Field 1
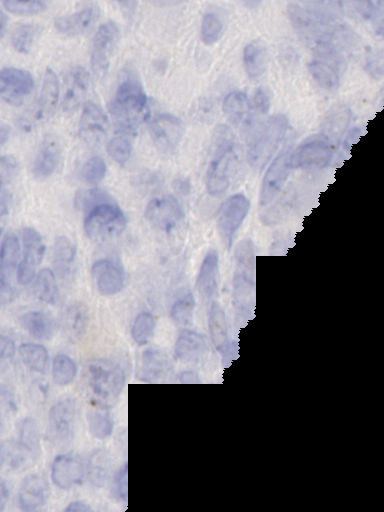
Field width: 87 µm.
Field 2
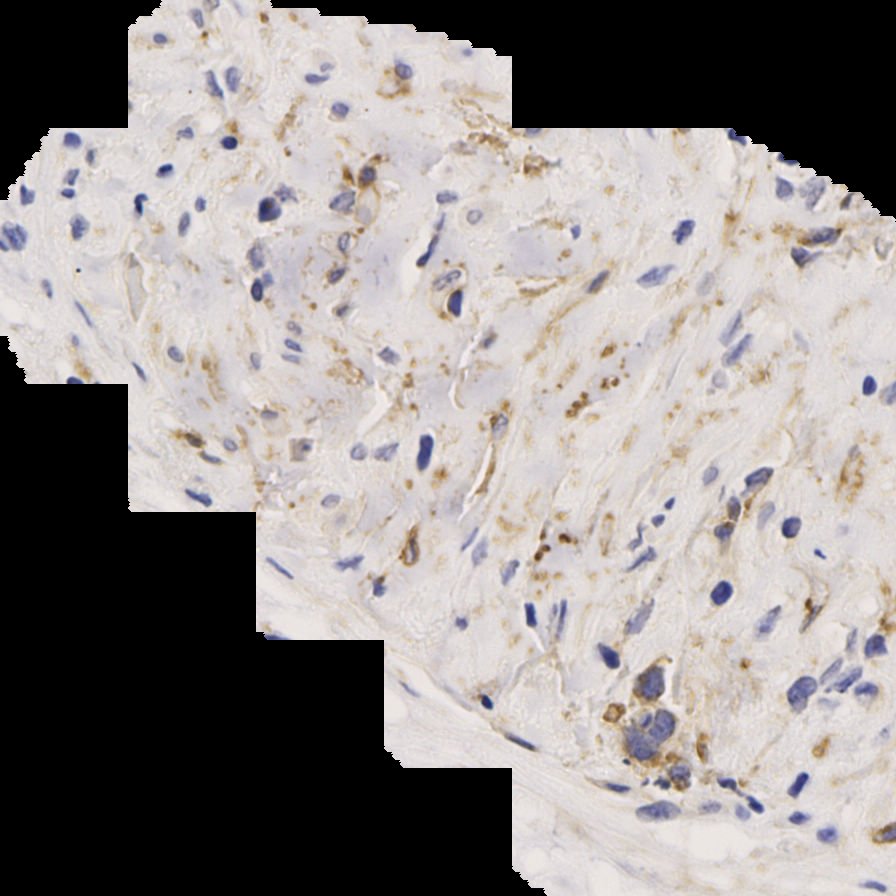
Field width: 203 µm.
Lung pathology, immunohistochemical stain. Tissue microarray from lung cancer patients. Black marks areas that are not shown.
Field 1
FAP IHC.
The field consists mainly of tumor cells.
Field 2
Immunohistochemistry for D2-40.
This field shows stroma.